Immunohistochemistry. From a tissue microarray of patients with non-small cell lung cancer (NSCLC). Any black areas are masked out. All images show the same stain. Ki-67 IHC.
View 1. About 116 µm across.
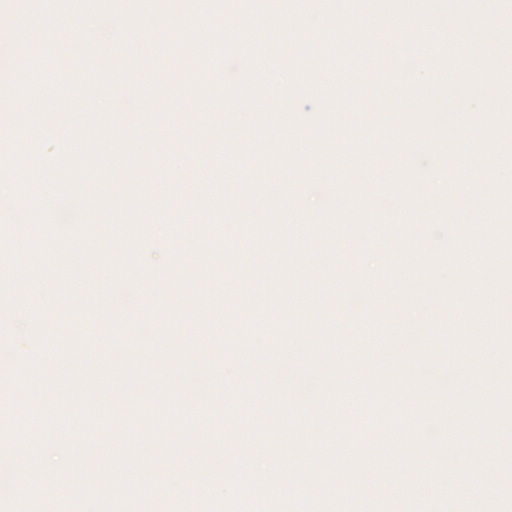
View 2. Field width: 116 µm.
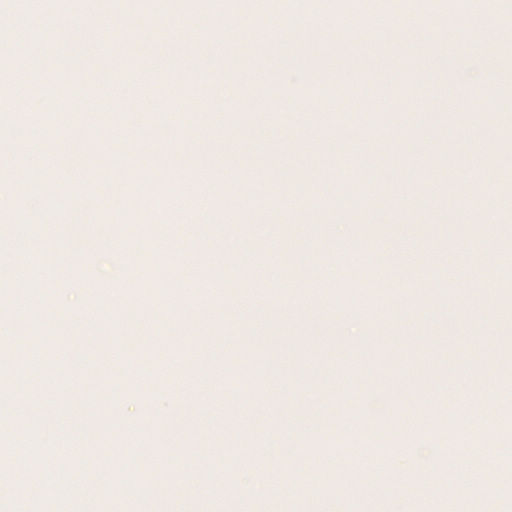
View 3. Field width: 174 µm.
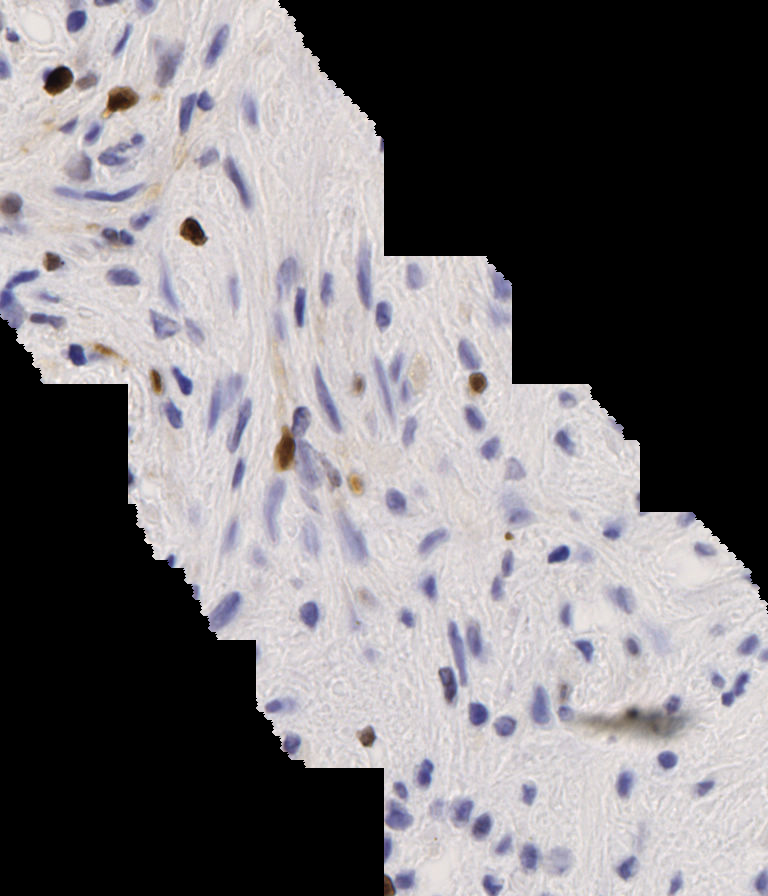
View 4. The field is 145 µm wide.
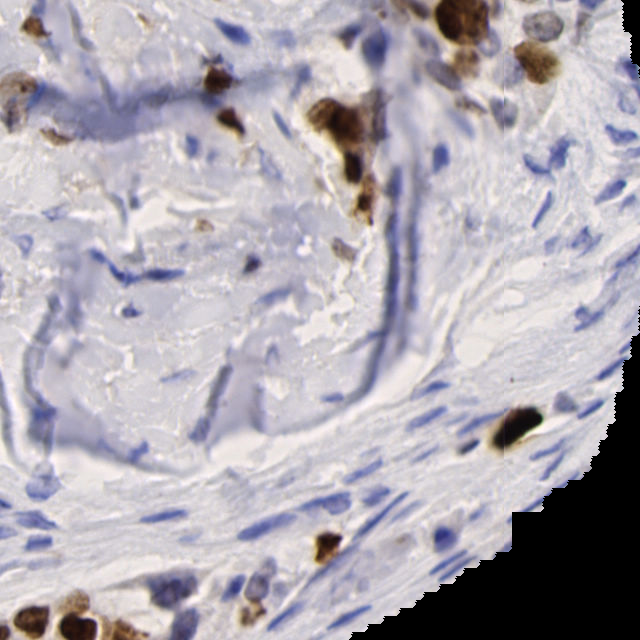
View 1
Tissue type: background.
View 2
Background.
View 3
The field consists mainly of stromal tissue.
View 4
Stromal tissue.